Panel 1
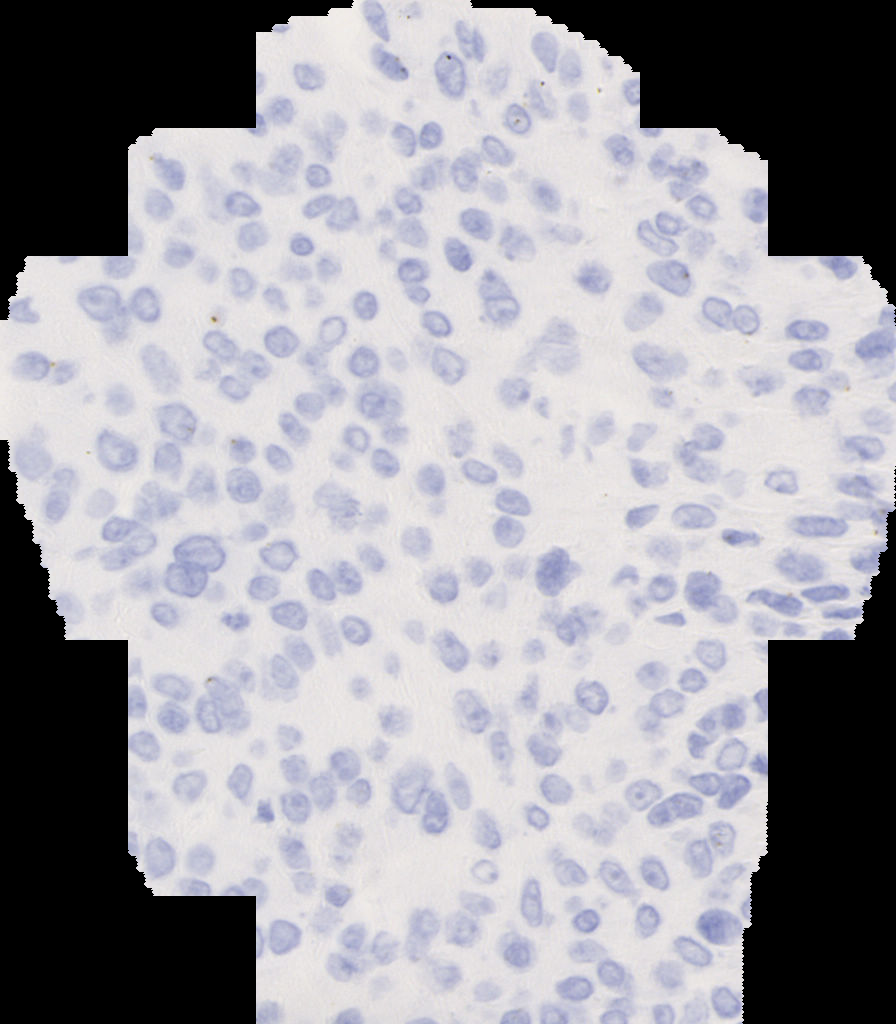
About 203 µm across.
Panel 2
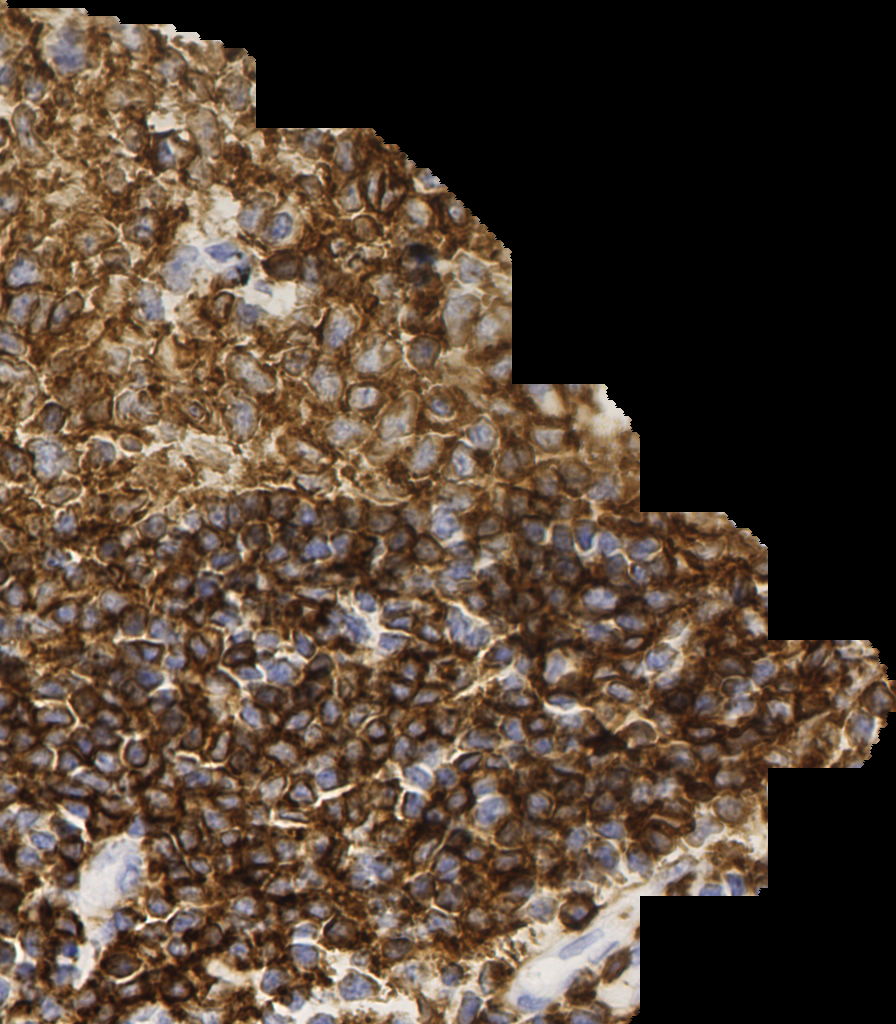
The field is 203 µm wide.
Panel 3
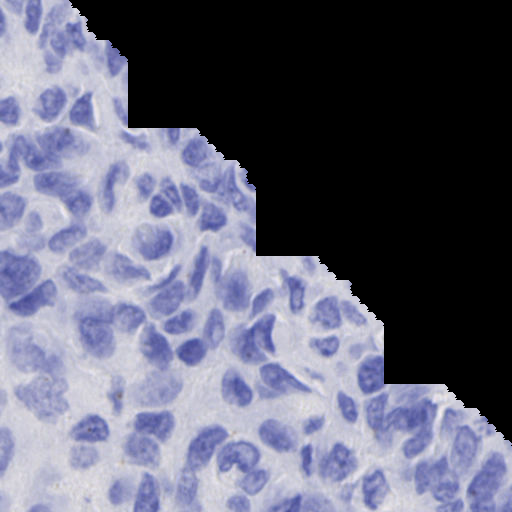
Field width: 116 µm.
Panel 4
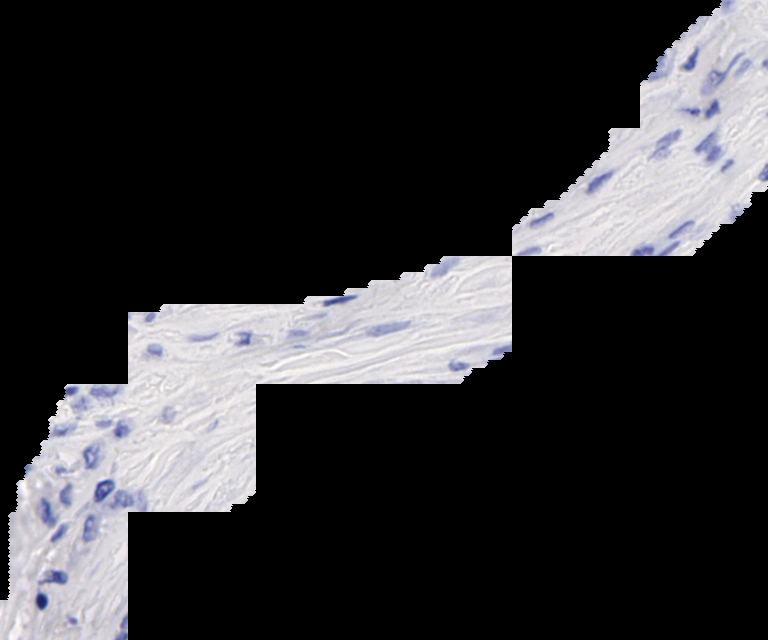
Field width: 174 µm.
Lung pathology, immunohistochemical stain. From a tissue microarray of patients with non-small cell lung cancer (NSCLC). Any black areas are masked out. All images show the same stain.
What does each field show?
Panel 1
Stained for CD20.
Tumor tissue.
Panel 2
Immune cells.
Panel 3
Tumor tissue.
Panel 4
Stromal tissue.